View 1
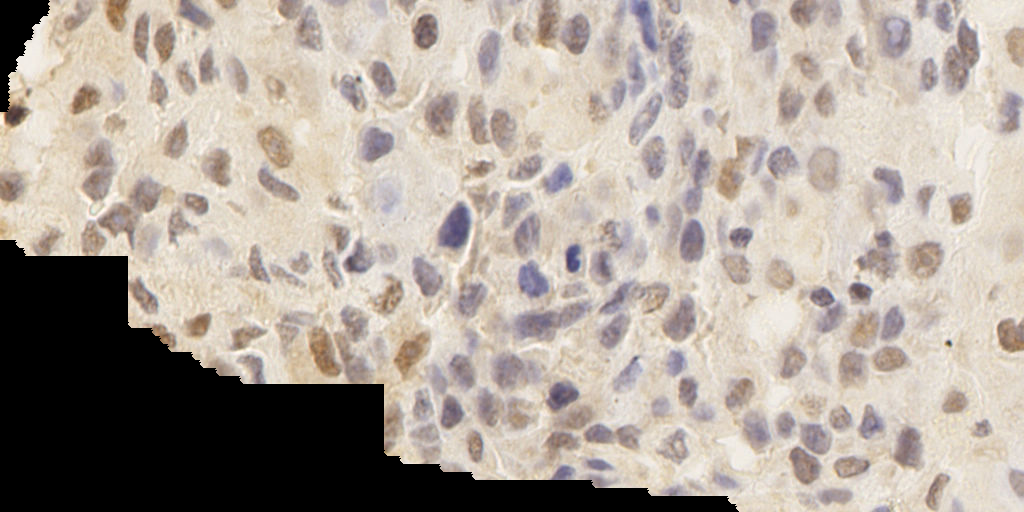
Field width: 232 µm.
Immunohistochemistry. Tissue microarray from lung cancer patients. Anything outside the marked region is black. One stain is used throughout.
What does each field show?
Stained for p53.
Tumor.
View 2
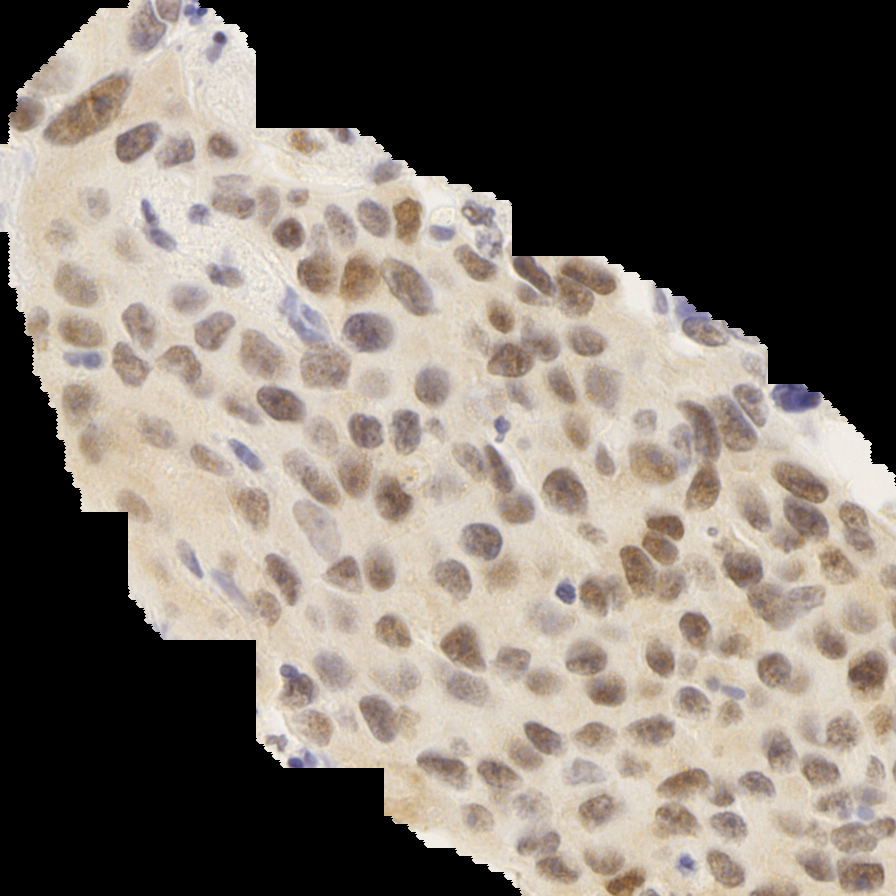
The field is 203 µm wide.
Tumor.